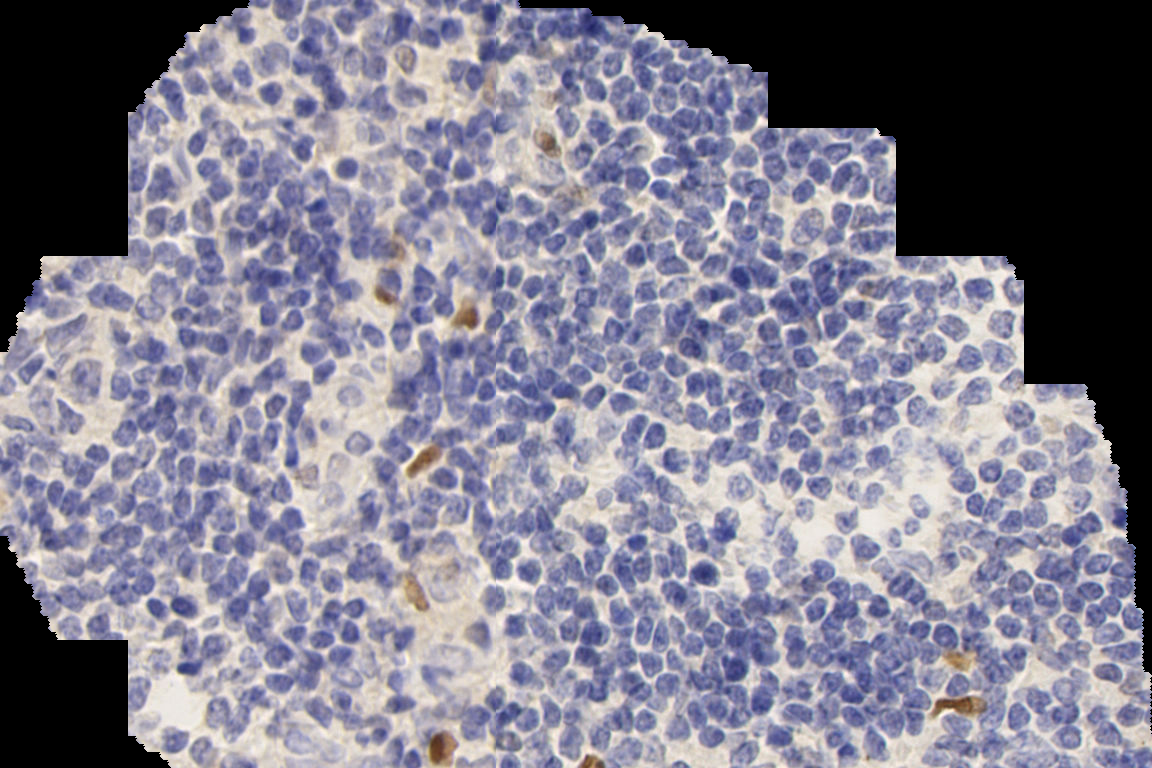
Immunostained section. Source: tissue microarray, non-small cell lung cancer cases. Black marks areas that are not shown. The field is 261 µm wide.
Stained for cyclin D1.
The region was marked as immune cells.